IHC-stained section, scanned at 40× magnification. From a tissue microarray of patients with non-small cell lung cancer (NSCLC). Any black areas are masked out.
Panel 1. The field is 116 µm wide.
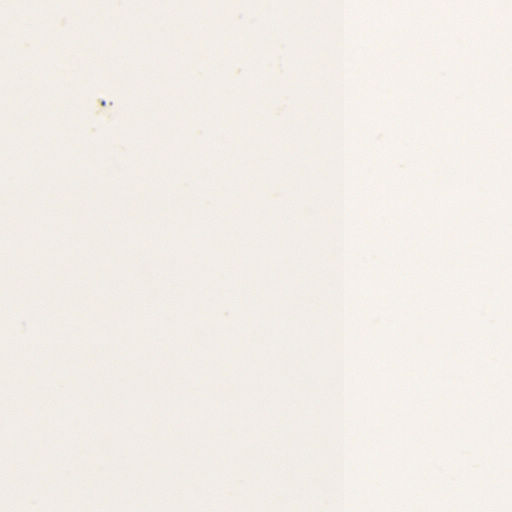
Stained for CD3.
Background.
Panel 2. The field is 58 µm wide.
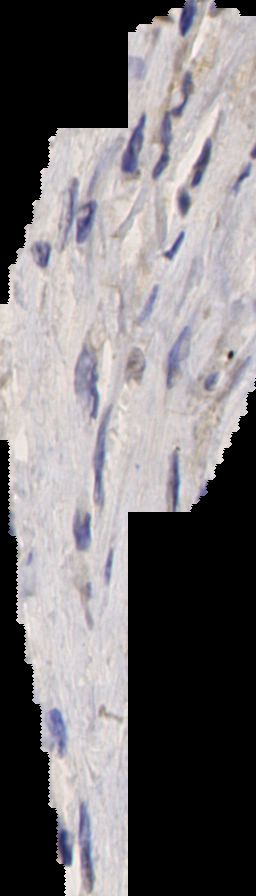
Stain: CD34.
Tissue type: stromal tissue.